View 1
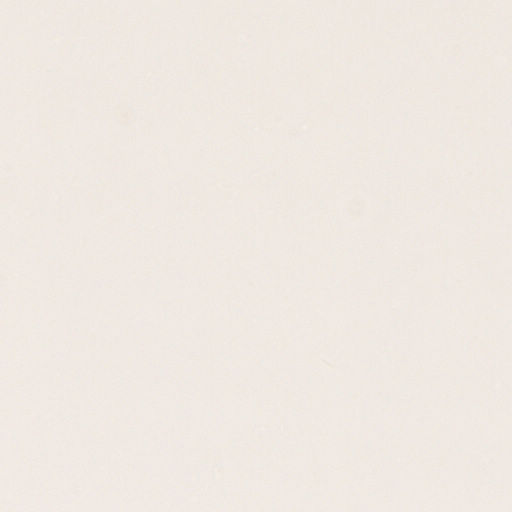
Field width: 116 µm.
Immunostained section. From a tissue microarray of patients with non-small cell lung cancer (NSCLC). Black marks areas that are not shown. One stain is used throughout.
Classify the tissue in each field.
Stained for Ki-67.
Background.
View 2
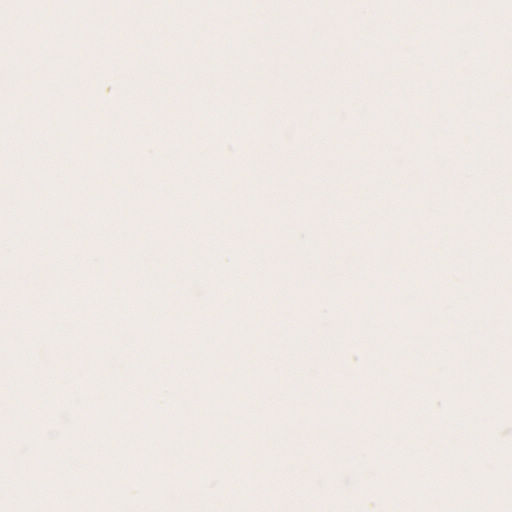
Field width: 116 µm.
Background.